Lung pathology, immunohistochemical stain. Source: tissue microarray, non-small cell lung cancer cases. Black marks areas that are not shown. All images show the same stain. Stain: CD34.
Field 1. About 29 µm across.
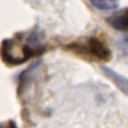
The region was marked as alveoli.
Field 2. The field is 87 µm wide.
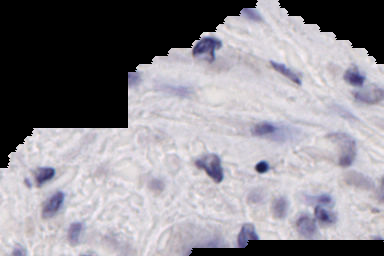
Tissue type: stromal tissue.
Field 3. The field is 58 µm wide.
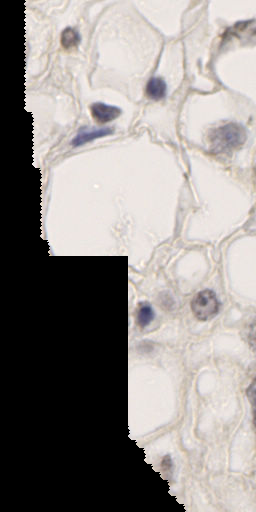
Tissue type: tumor tissue.
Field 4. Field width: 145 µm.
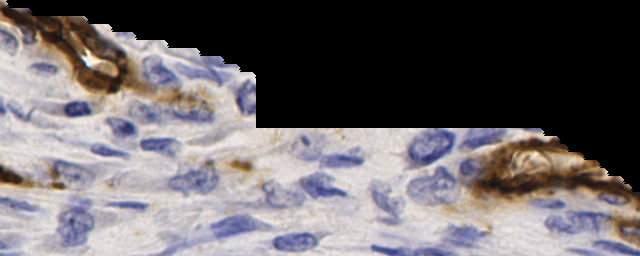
Stromal tissue.
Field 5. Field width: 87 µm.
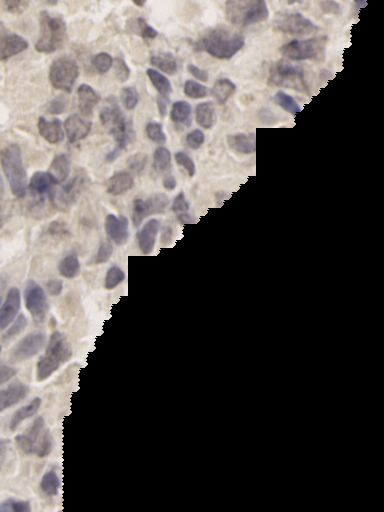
Tumor tissue.